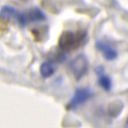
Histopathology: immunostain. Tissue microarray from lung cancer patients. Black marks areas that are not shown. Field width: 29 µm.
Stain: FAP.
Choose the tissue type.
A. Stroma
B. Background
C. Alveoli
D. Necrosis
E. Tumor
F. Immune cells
C. Alveoli